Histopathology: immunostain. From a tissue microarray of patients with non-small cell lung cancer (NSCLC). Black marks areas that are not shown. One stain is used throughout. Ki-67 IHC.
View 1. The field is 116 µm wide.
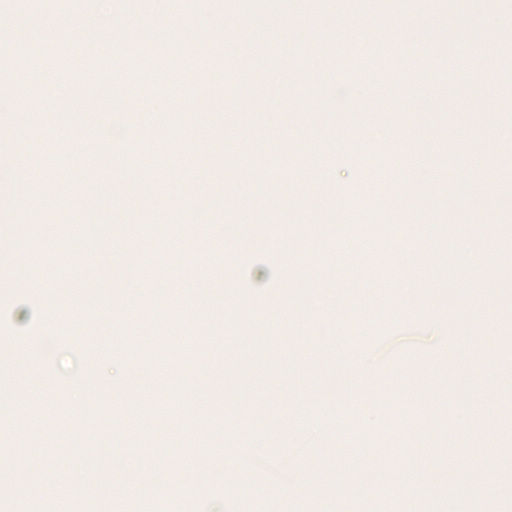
Background.
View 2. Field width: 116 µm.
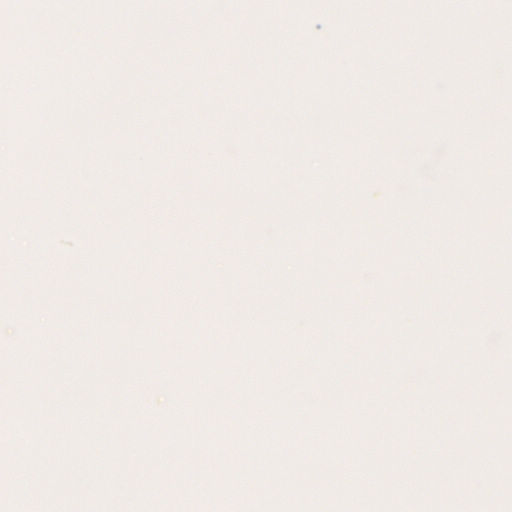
Background.
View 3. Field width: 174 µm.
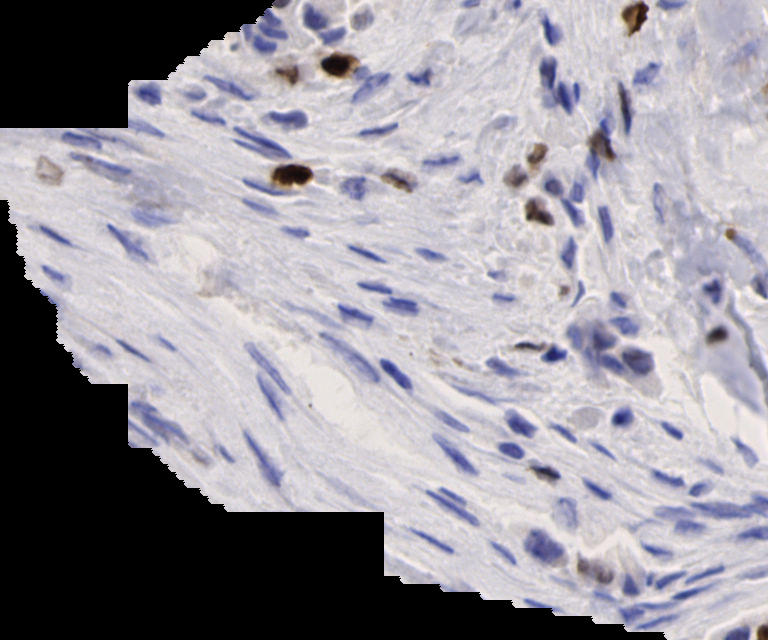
Stroma.